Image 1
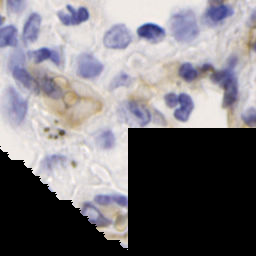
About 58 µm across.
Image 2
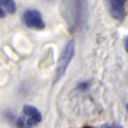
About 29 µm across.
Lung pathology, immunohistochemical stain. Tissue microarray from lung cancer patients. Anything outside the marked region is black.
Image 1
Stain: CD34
Tissue: alveoli
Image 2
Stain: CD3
Tissue: alveoli